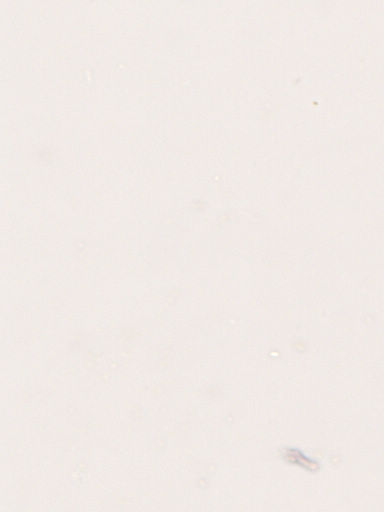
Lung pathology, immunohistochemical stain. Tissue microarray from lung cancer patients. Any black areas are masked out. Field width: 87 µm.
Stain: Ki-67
Tissue: background